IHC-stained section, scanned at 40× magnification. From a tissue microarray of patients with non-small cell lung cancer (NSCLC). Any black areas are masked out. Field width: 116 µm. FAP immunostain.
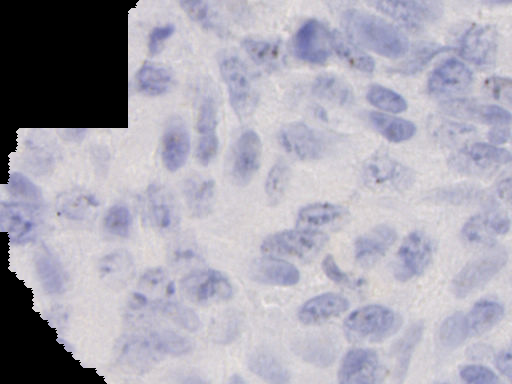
Tissue: tumor